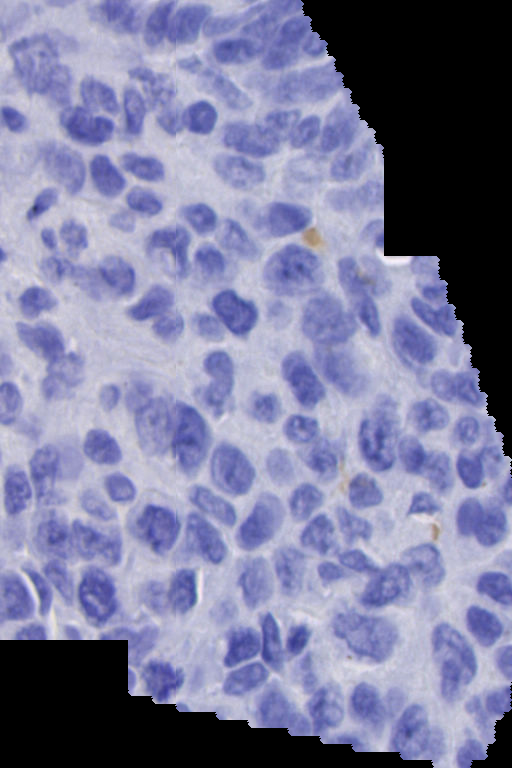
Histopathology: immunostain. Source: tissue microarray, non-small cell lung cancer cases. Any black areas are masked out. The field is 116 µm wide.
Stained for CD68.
This field shows tumor cells.